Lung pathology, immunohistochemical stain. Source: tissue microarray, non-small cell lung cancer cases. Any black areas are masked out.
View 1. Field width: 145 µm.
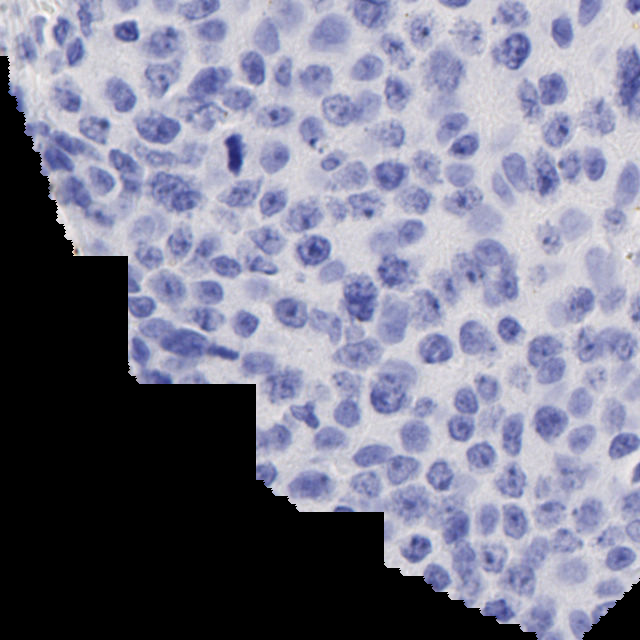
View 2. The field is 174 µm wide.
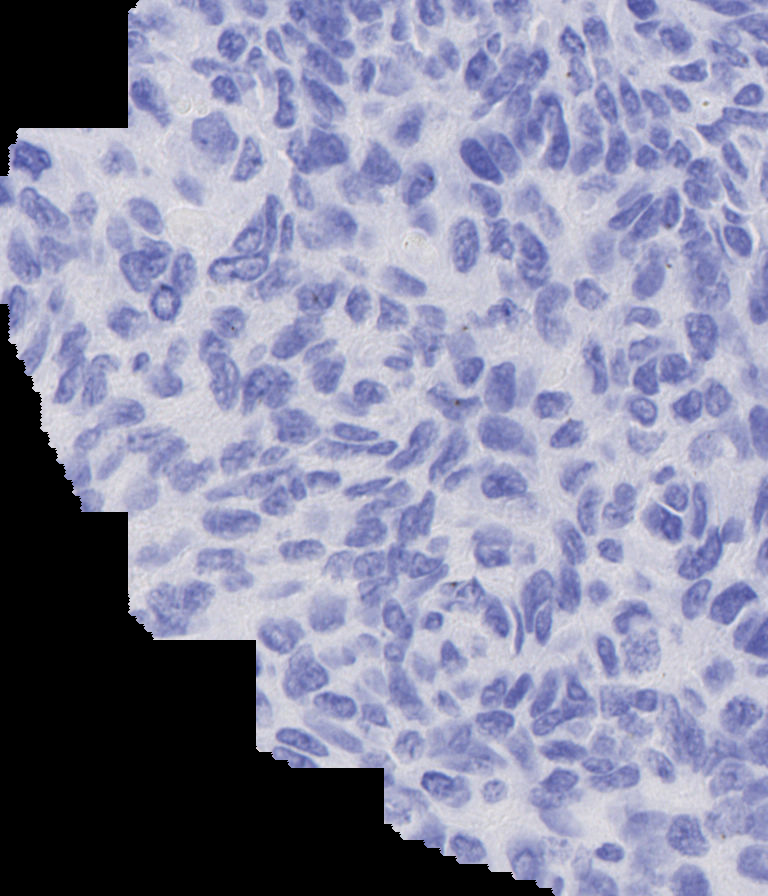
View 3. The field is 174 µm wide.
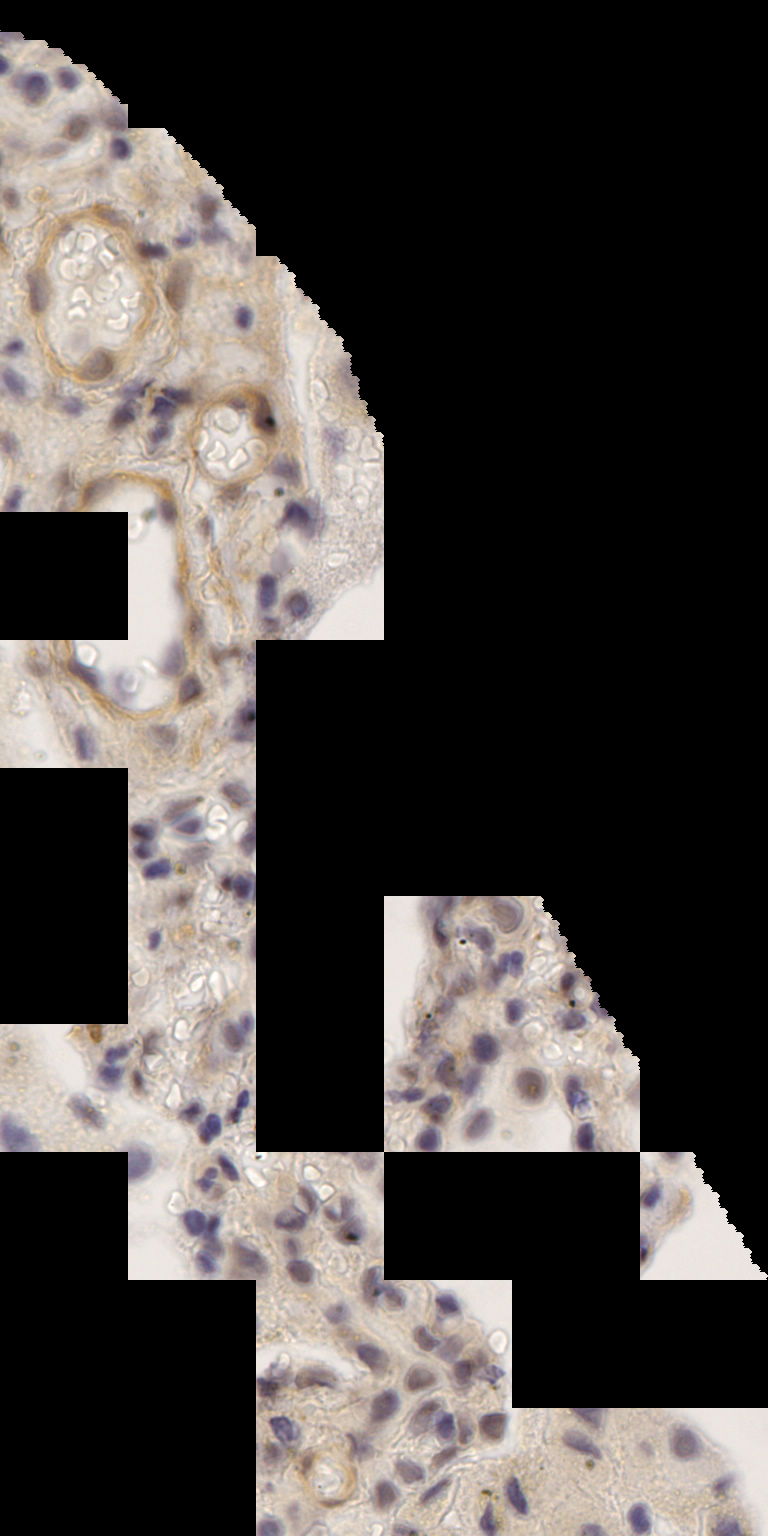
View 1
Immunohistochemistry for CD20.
Tissue type: tumor tissue.
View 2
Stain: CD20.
The region was marked as tumor tissue.
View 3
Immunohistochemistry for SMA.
Predominantly alveolar tissue.